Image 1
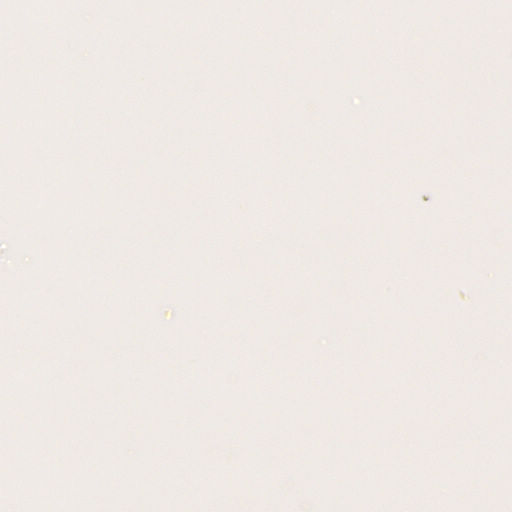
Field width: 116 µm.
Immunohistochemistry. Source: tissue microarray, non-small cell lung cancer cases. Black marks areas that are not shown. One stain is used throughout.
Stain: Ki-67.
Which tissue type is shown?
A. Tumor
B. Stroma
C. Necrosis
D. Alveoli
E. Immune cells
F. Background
F. Background
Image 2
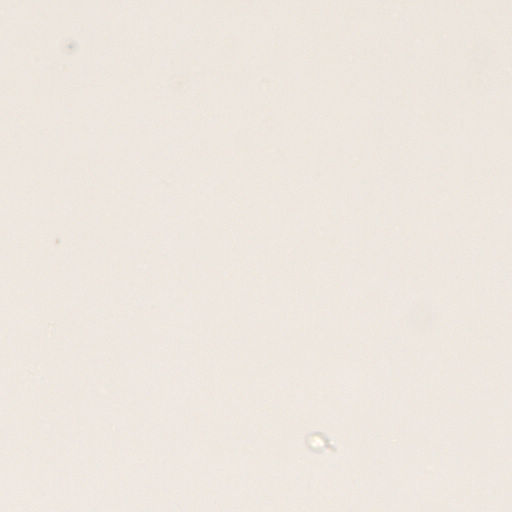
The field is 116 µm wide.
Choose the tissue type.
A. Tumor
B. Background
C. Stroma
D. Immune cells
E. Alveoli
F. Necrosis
B. Background